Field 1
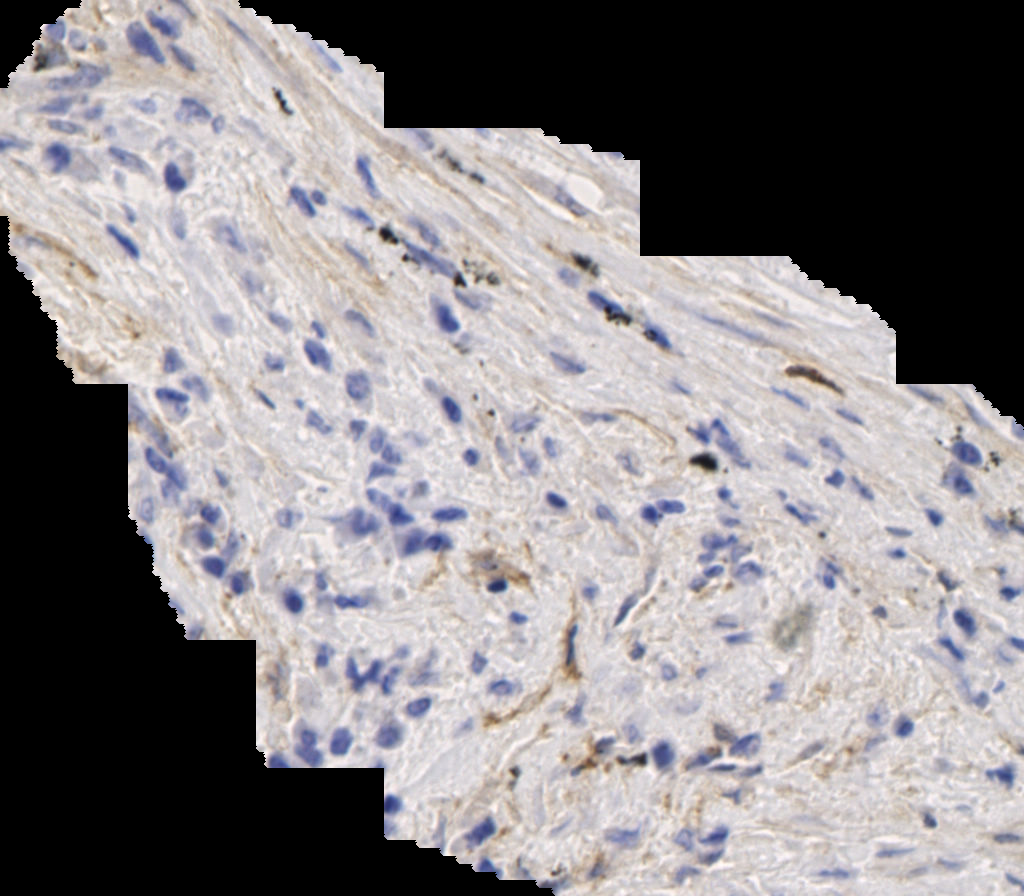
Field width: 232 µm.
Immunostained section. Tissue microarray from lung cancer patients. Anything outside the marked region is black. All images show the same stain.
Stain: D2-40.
This field shows stroma.
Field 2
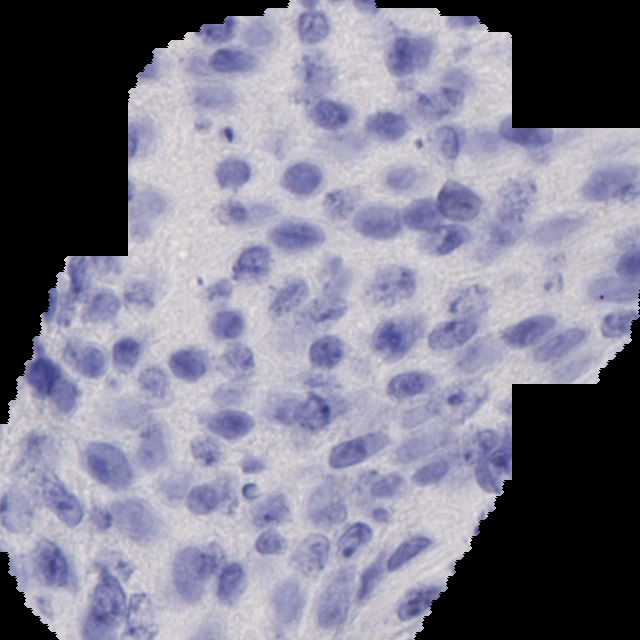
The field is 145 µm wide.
Predominantly tumor tissue.
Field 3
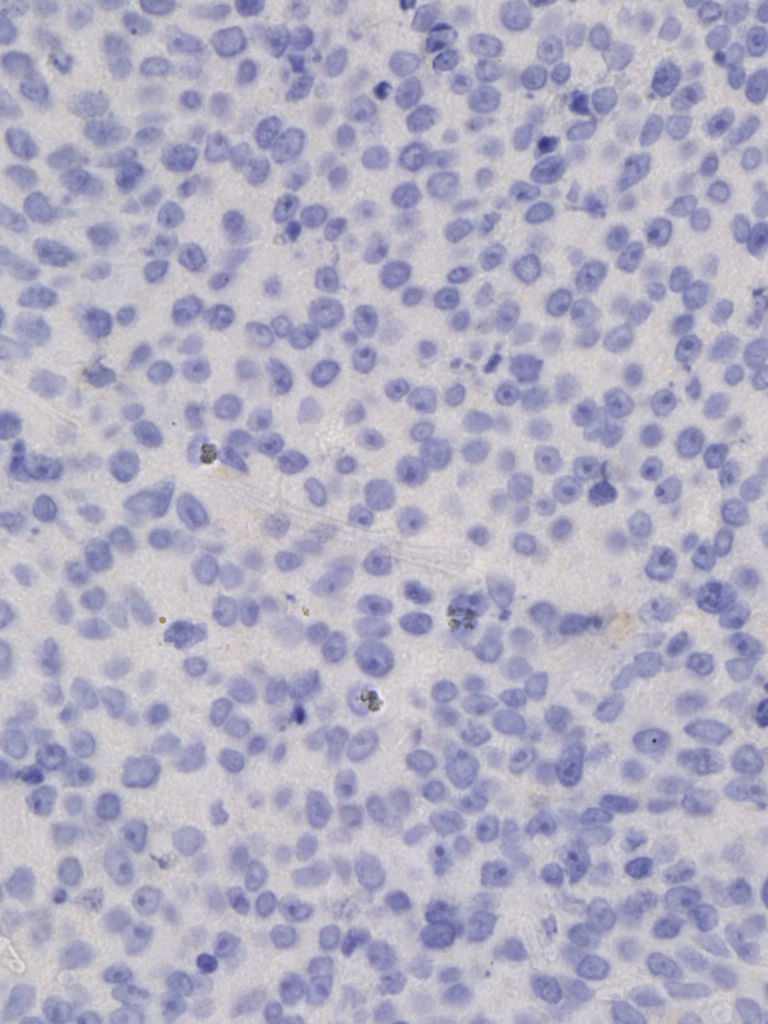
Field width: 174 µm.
The field consists mainly of tumor tissue.
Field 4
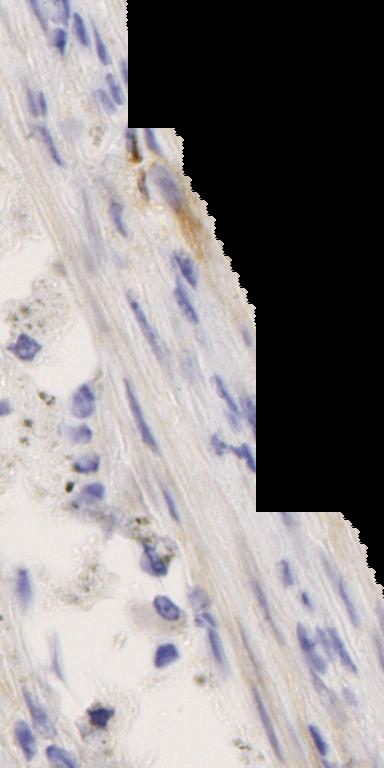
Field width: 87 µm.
The region was marked as stroma.